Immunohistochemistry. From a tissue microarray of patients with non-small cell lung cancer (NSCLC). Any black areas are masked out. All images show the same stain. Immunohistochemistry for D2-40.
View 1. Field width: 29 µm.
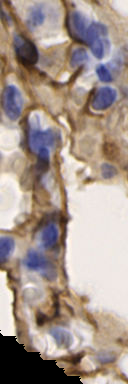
Alveolar tissue.
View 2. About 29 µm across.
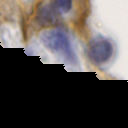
Predominantly alveolar tissue.